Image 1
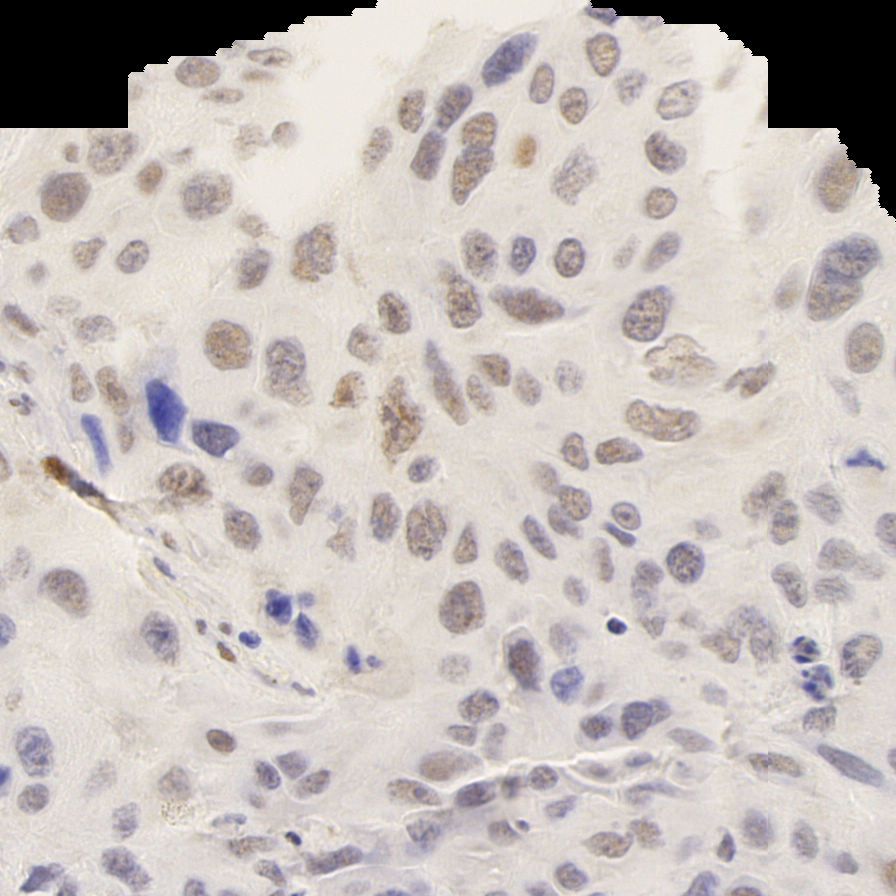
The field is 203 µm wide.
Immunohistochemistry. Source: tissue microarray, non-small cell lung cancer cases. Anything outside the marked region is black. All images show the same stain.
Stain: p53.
Tumor tissue.
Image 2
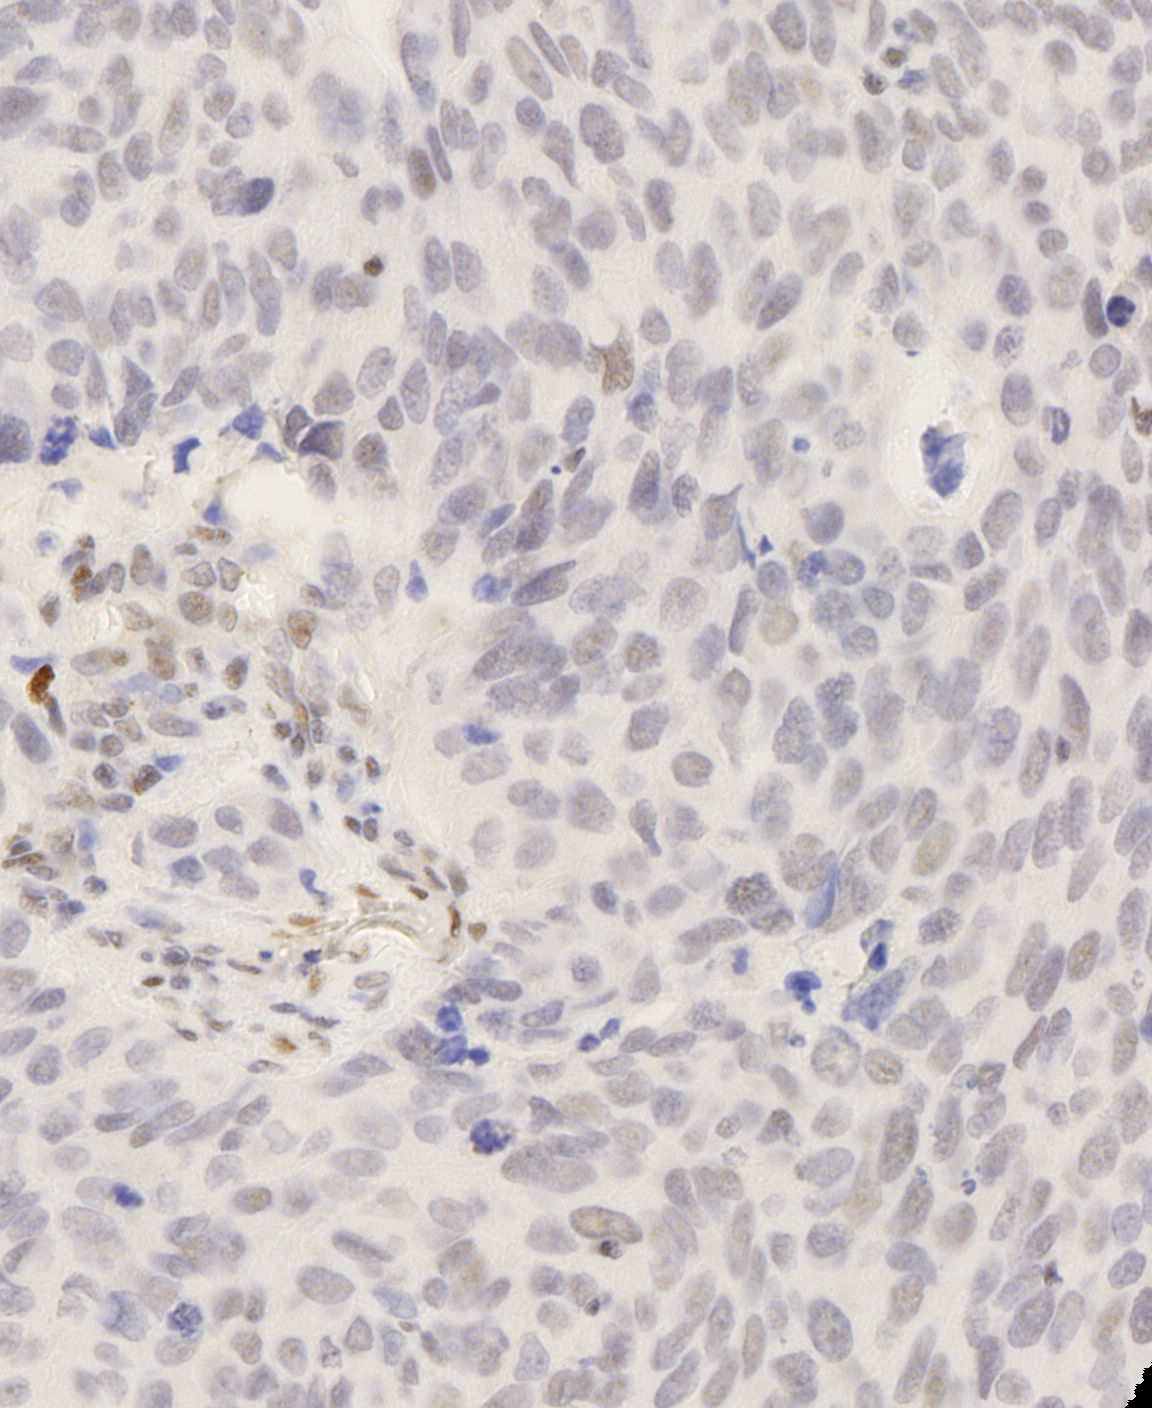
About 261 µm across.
The region was marked as tumor tissue.
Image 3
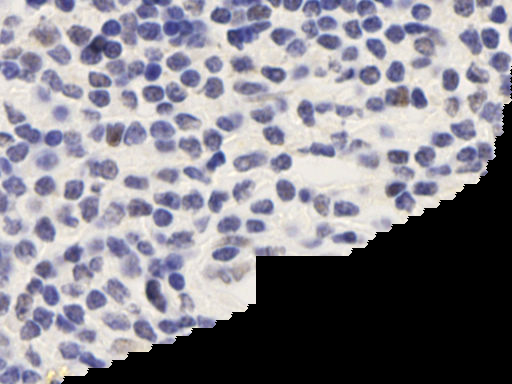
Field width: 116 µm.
The region was marked as immune cells.